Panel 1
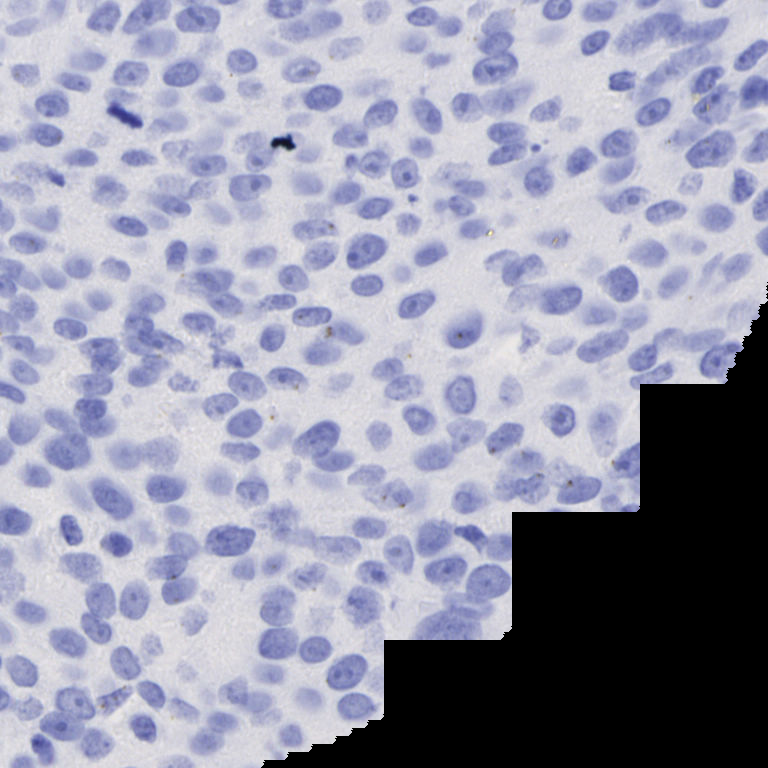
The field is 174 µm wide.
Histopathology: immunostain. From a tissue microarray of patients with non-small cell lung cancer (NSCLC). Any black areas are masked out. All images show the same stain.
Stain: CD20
Tissue: tumor
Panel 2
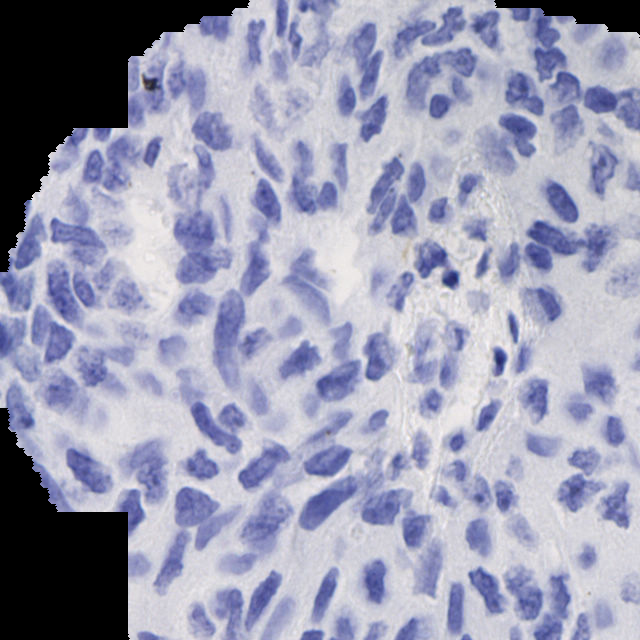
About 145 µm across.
Tissue: tumor
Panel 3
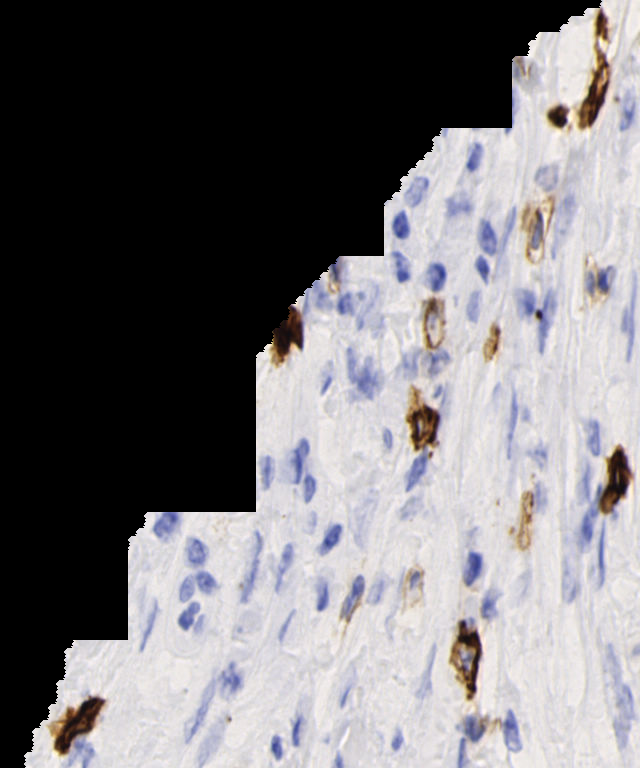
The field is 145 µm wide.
Tissue: stroma